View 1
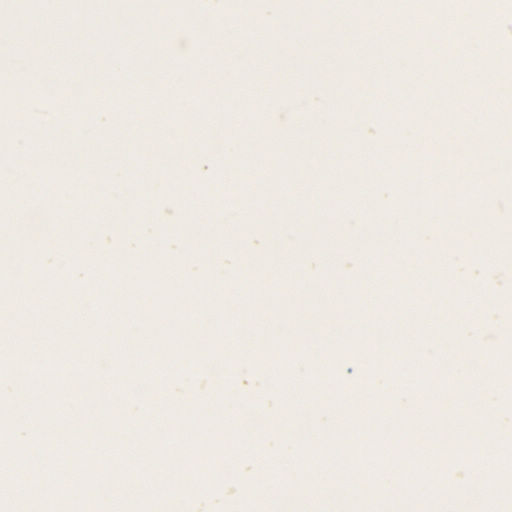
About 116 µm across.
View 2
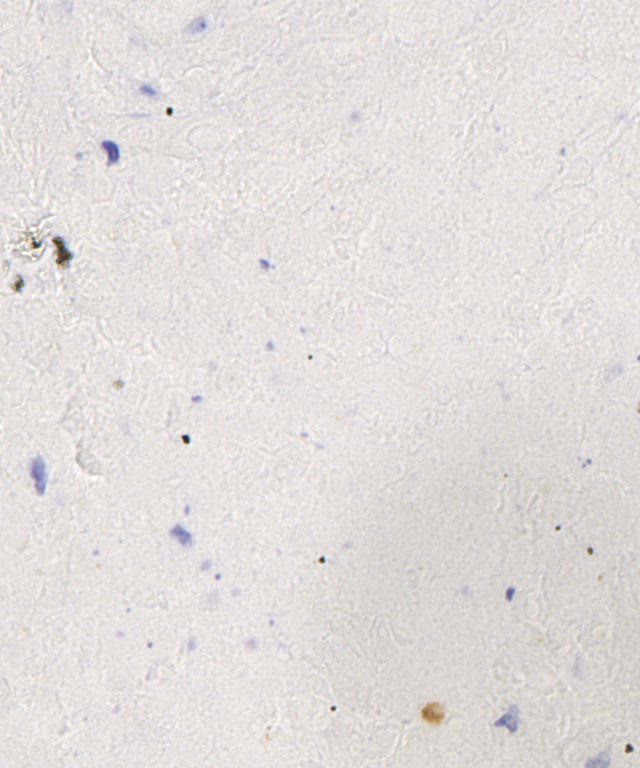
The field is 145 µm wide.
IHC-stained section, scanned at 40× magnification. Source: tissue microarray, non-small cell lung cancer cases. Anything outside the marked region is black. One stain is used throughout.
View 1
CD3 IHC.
Labeled "background".
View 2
The field consists mainly of necrosis.